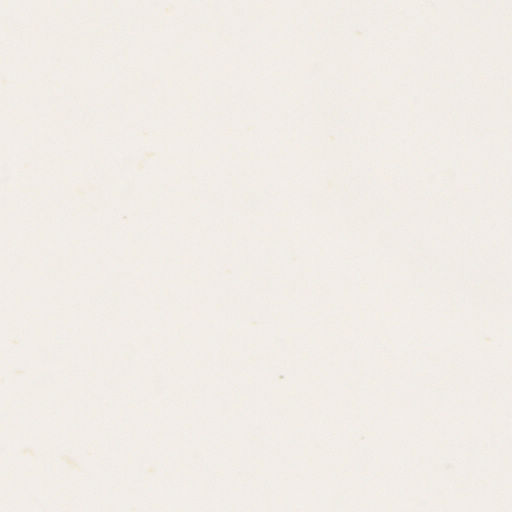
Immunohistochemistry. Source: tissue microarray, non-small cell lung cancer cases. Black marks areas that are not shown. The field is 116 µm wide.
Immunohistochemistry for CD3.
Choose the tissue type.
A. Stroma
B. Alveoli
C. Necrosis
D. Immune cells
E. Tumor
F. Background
F. Background